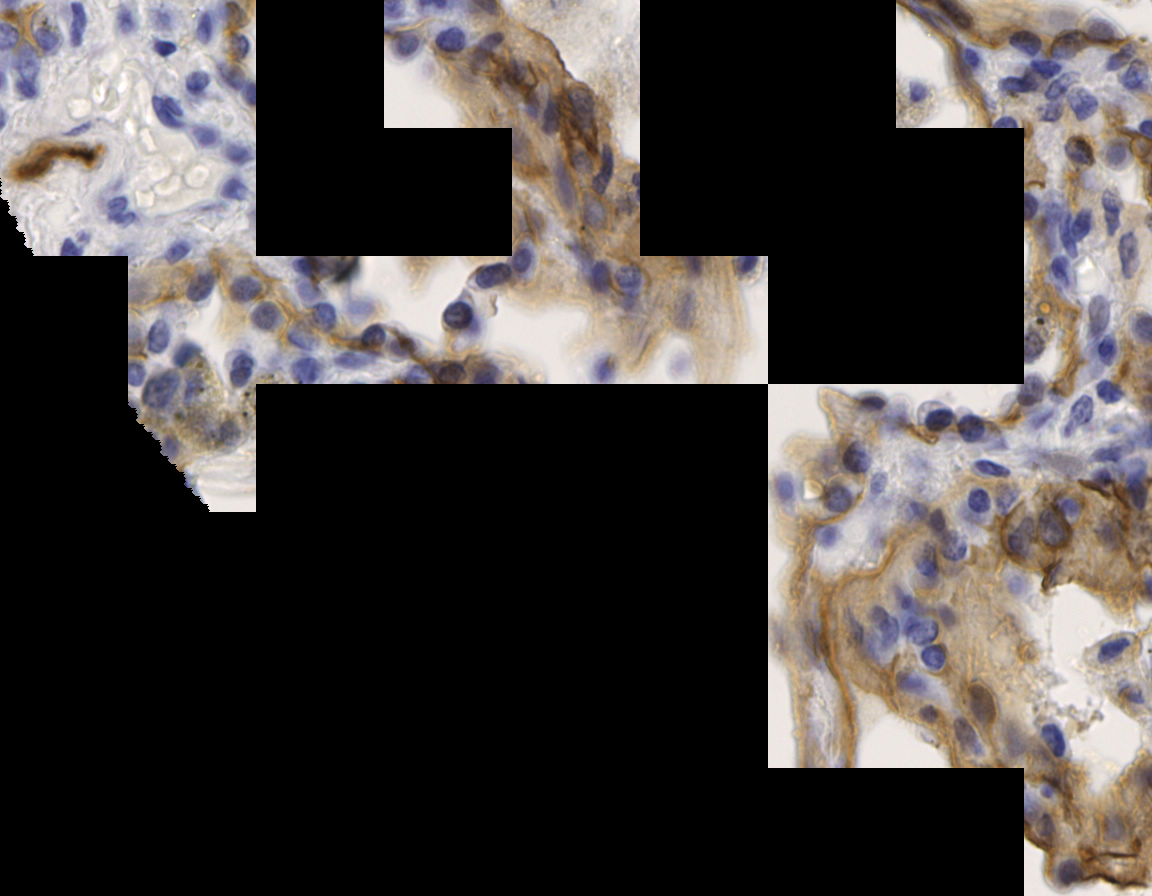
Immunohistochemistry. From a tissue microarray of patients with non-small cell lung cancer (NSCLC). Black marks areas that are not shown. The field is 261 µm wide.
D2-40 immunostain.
Predominantly alveolar tissue.